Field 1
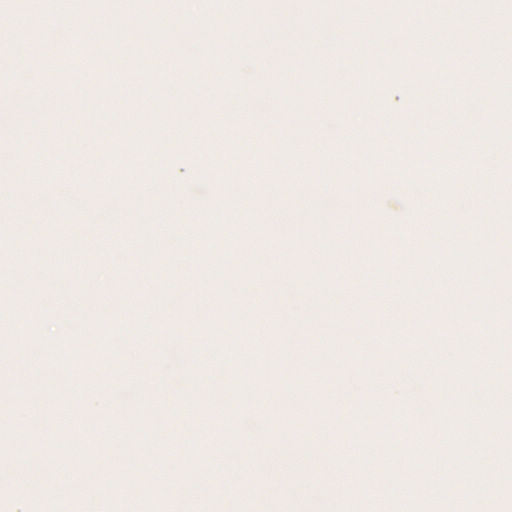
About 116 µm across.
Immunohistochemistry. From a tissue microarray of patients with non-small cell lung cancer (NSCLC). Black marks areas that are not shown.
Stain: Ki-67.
Tissue type: background.
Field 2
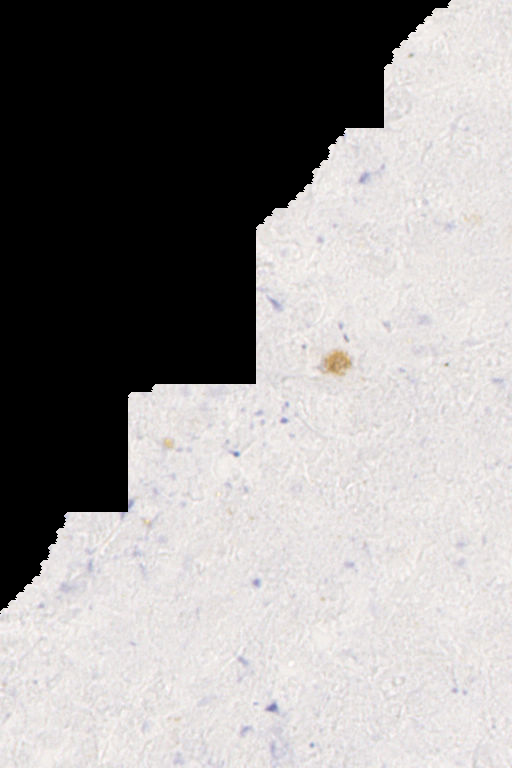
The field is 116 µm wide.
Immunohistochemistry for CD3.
Tissue type: necrotic tissue.